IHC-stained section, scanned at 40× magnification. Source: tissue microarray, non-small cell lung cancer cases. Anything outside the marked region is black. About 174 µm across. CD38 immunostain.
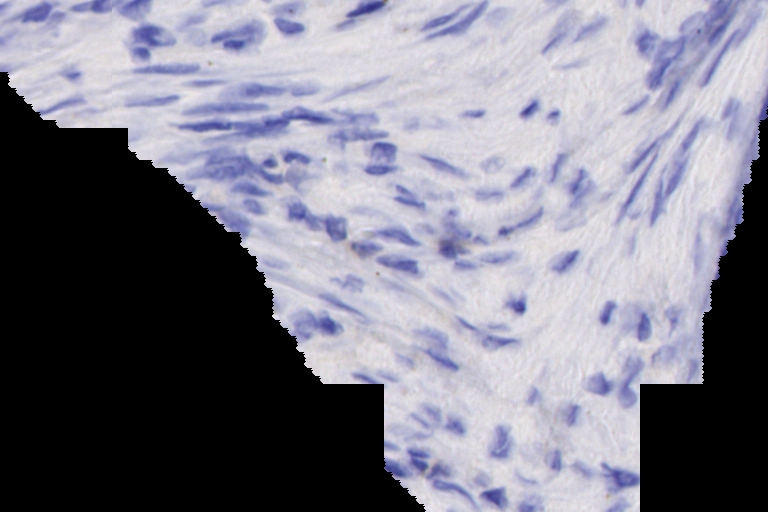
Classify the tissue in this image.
Stromal tissue.